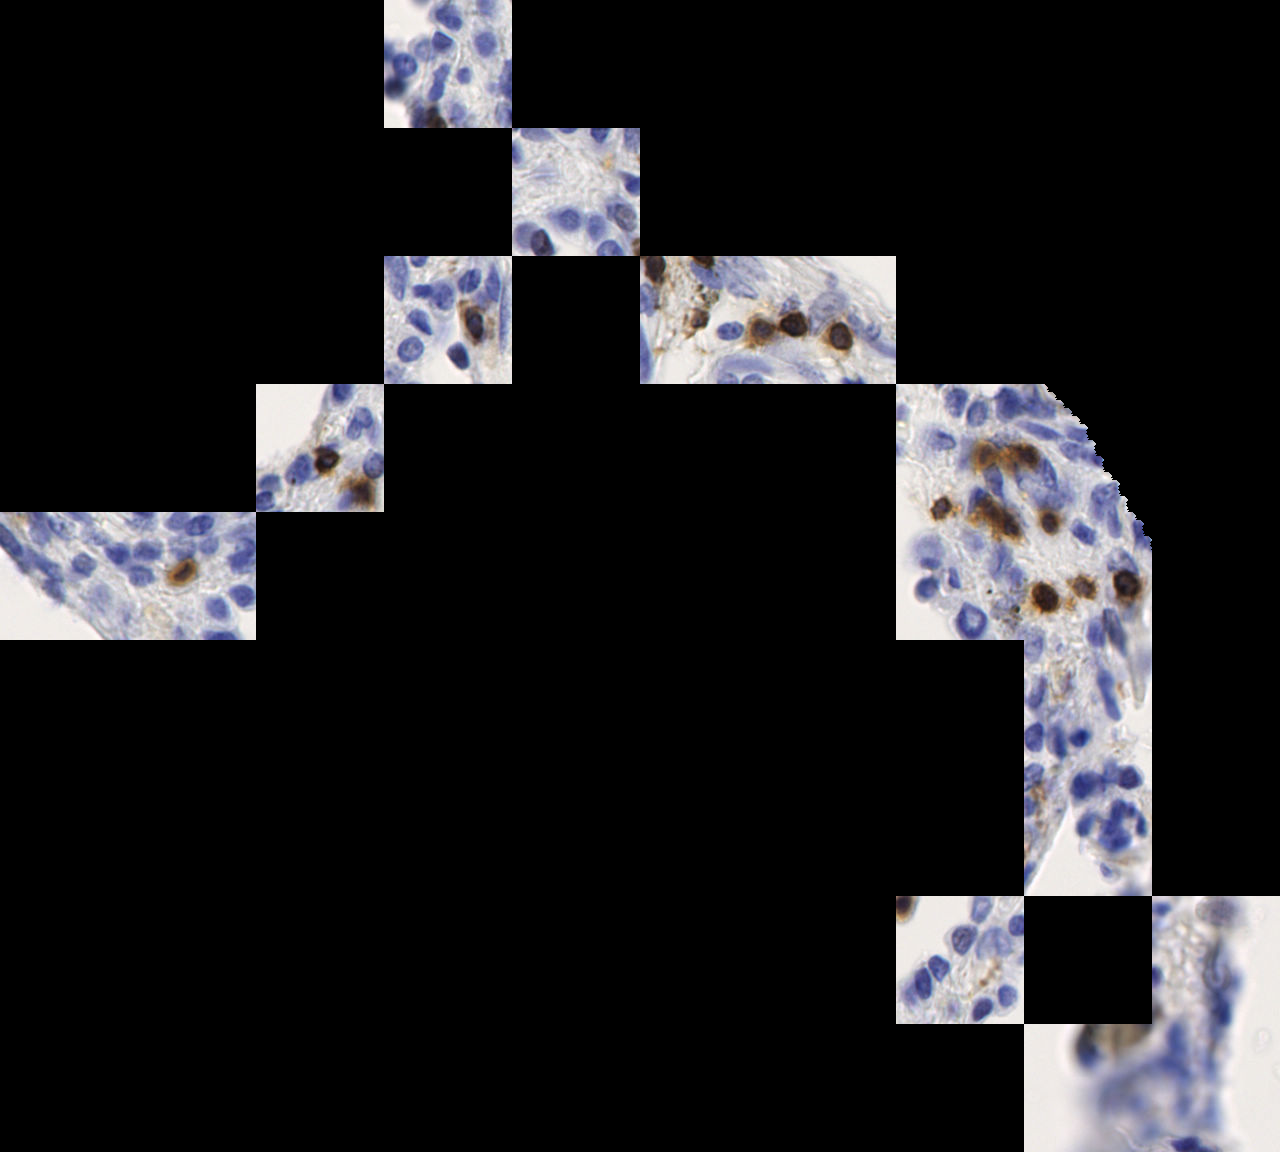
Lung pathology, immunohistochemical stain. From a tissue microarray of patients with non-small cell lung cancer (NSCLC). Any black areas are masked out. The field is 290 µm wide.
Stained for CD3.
Tissue type: alveoli.